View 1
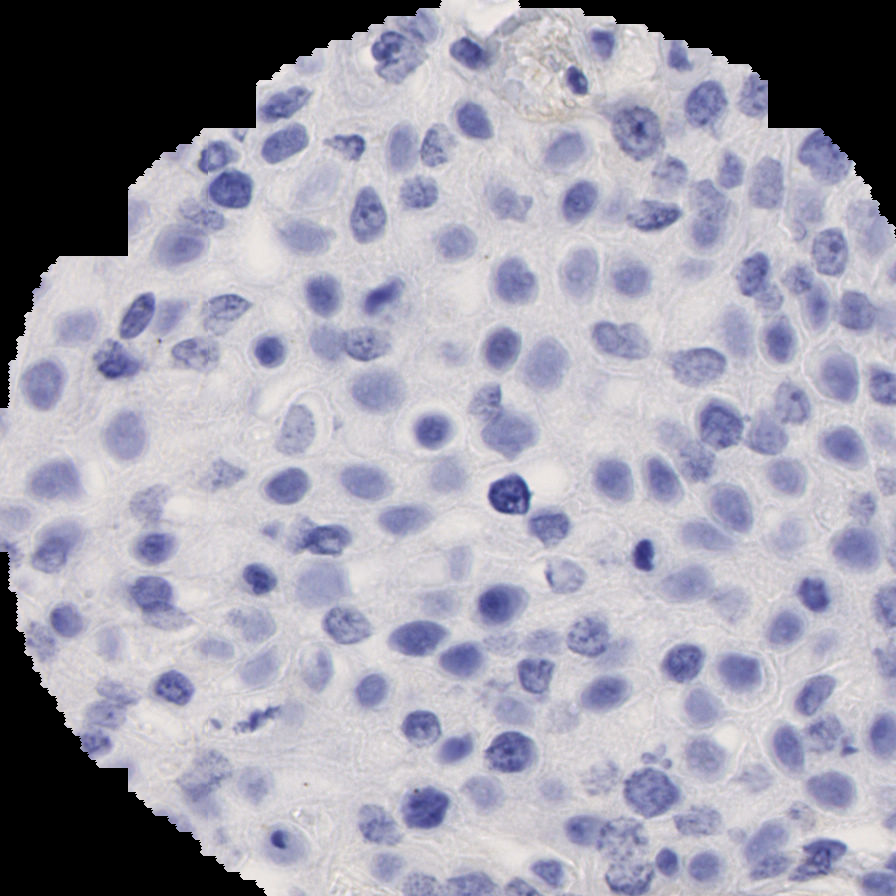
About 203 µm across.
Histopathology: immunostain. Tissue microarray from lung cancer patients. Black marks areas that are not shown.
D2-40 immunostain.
This field shows tumor.
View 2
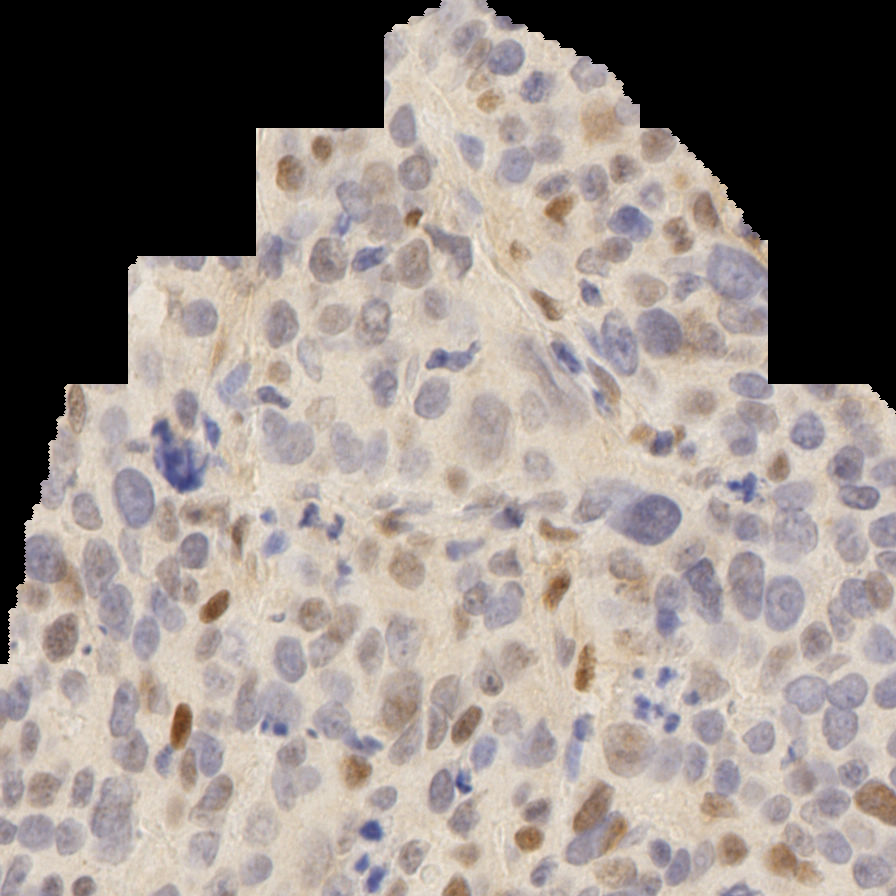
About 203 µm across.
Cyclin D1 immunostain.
Predominantly tumor.
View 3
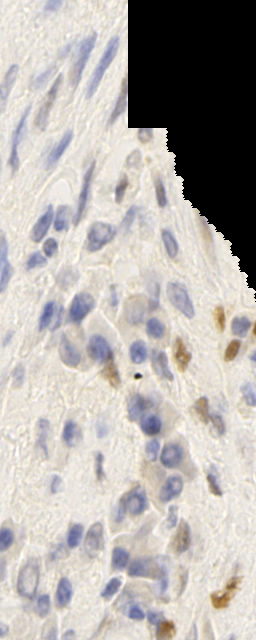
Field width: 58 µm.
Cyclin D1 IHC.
Tissue type: stromal tissue.
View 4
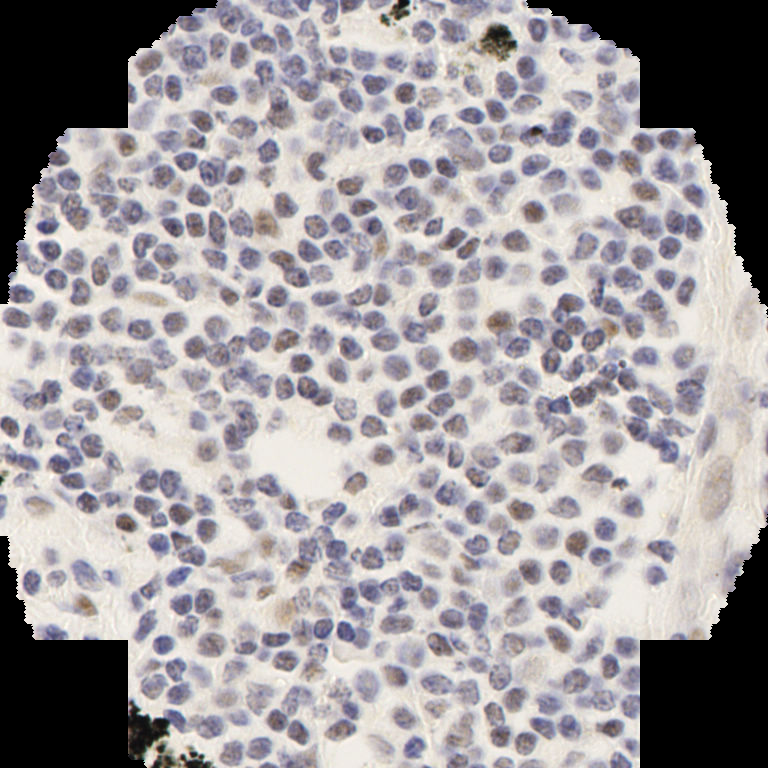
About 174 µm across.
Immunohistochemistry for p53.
Immune cells.
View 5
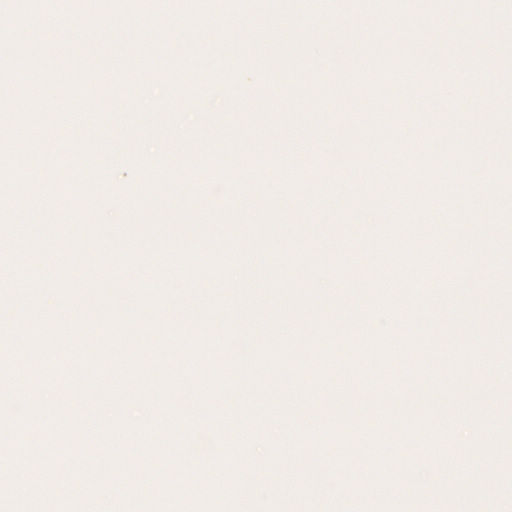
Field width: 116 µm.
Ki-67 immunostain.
Background.